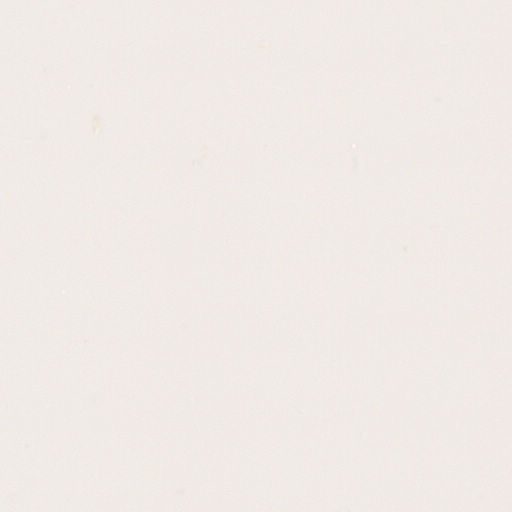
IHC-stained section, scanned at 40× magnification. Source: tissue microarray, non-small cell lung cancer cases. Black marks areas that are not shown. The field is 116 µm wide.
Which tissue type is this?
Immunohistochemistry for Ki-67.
Background.